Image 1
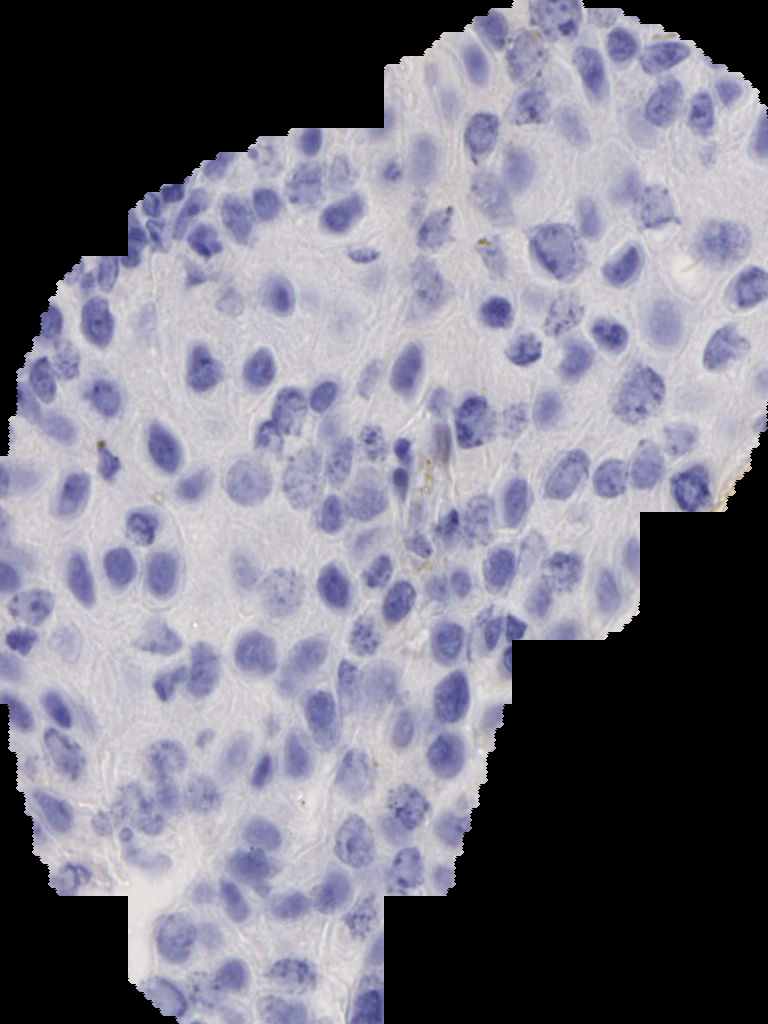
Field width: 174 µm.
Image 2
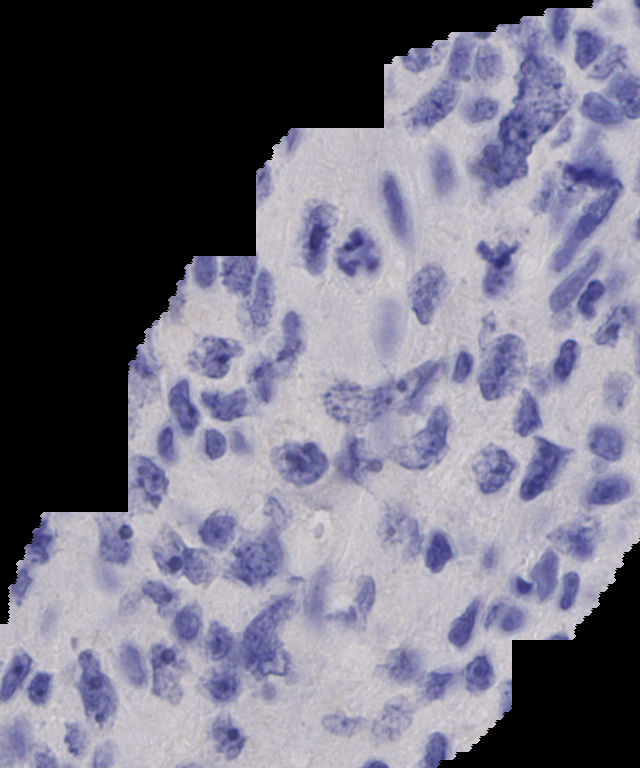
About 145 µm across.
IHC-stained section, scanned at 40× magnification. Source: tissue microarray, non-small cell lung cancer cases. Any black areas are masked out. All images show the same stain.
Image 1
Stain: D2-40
Tissue: tumor
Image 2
Tissue: tumor